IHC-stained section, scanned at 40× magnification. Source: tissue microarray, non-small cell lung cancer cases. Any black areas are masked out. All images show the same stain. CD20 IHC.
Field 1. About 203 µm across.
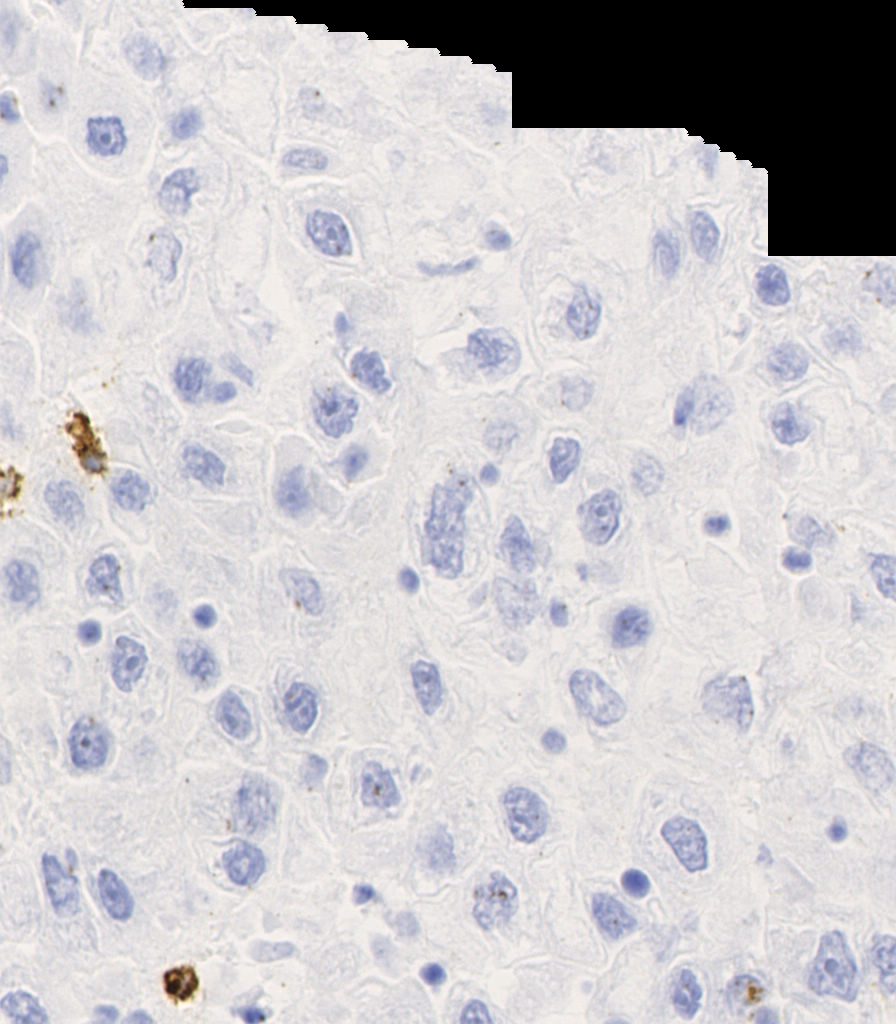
Tumor.
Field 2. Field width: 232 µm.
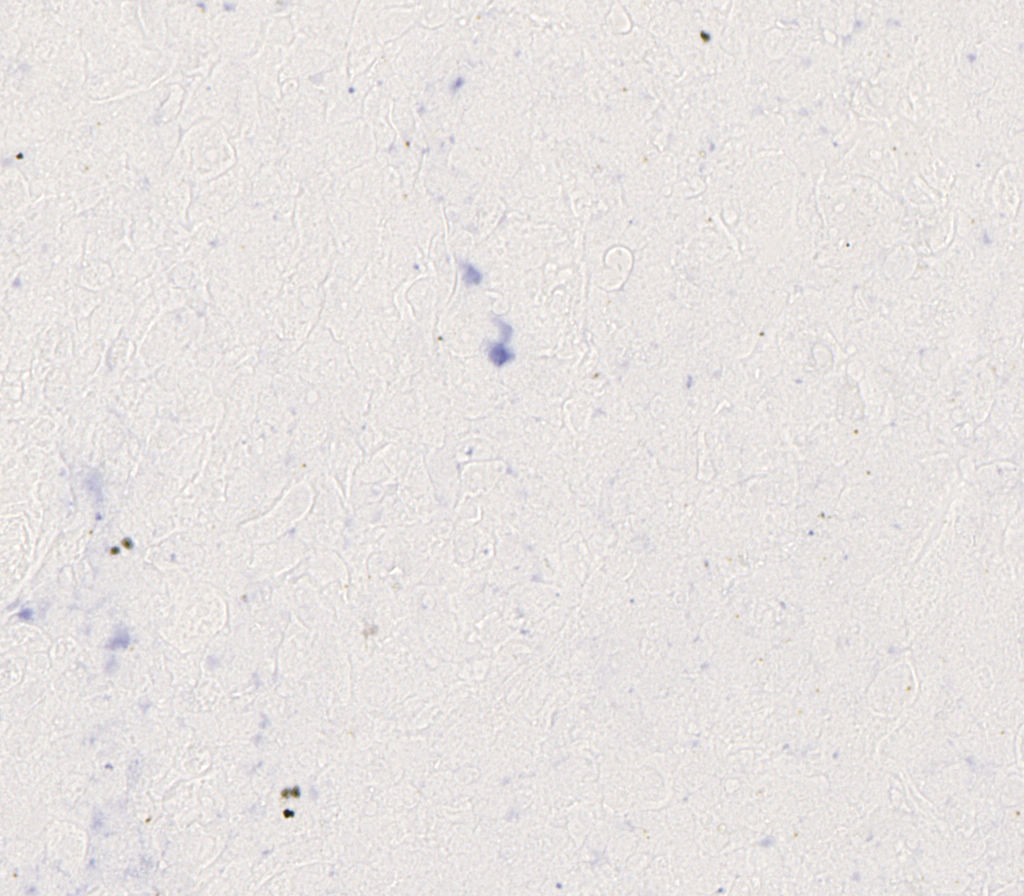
The region was marked as necrotic tissue.